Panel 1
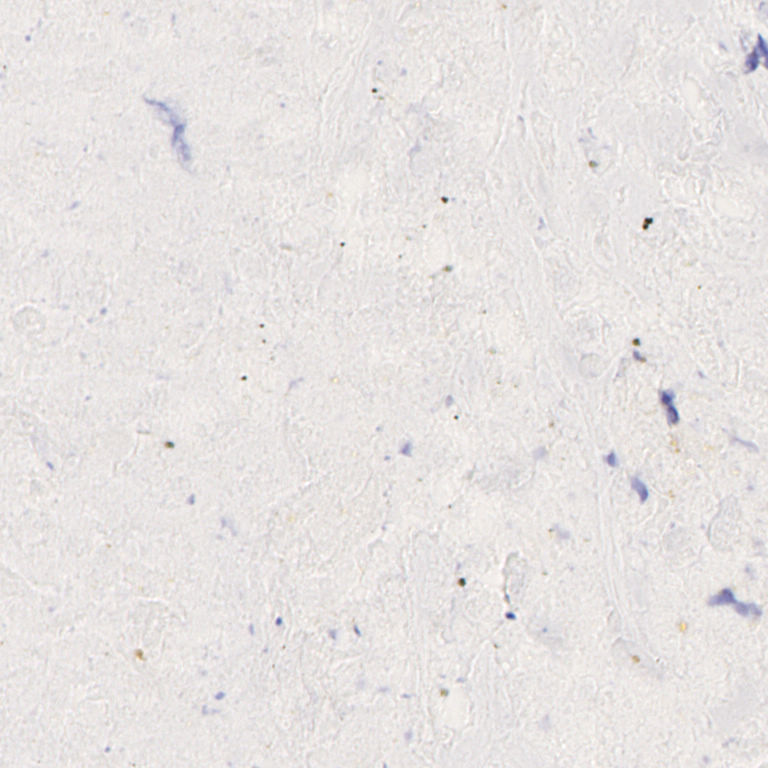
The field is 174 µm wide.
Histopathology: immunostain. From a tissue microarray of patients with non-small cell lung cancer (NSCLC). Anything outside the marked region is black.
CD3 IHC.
{"tissue": "necrosis"}
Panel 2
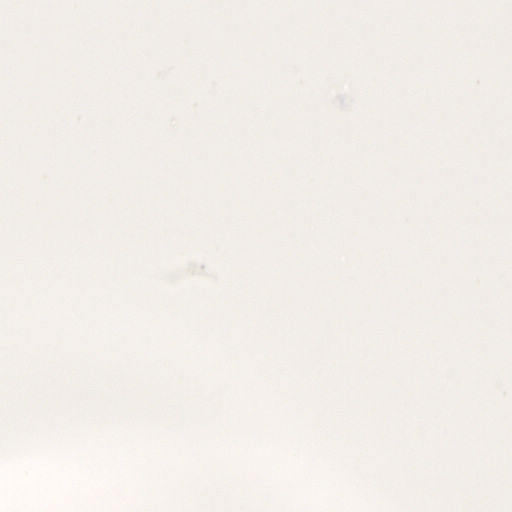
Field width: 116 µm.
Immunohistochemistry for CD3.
{"tissue": "background"}
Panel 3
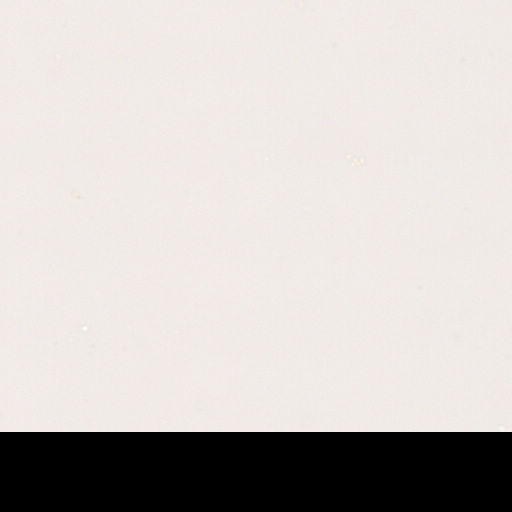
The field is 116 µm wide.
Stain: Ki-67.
{"tissue": "background"}
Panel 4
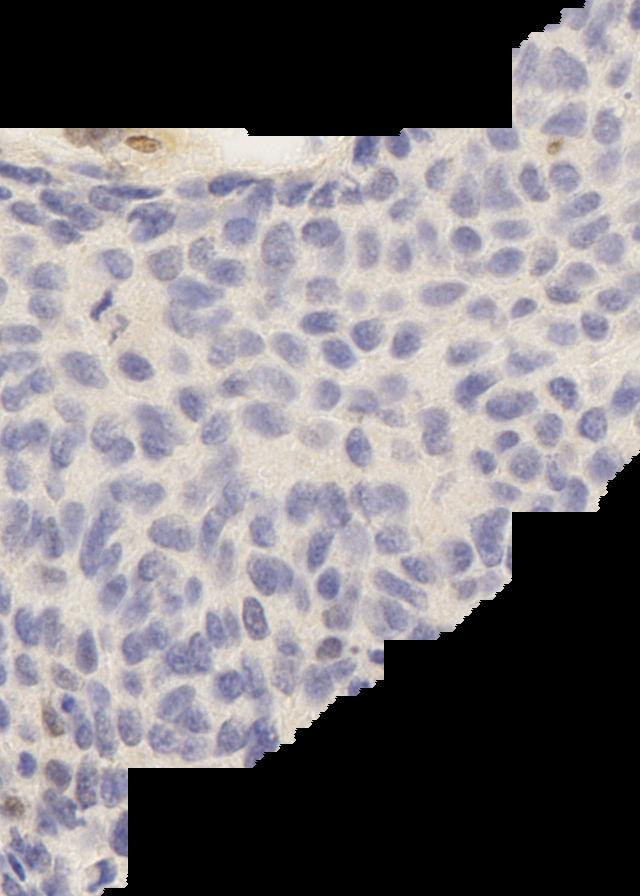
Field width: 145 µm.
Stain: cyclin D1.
{"tissue": "tumor"}